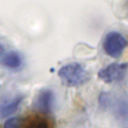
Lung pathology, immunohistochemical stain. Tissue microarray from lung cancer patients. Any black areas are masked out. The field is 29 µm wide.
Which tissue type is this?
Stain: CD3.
Alveoli.